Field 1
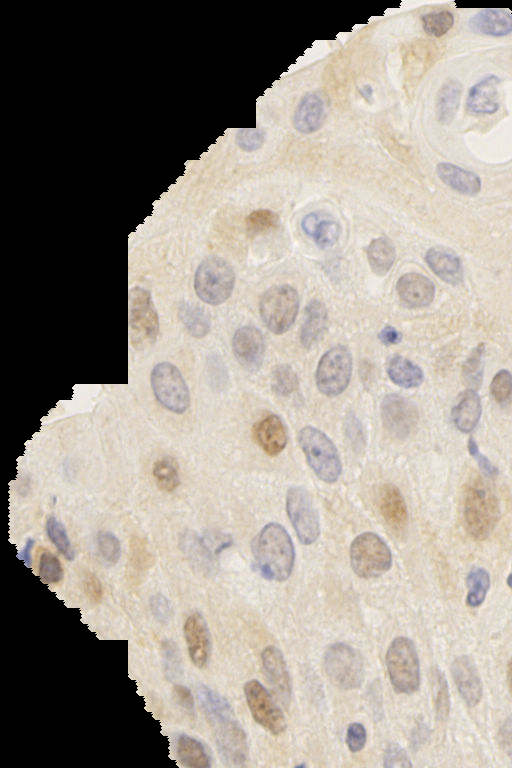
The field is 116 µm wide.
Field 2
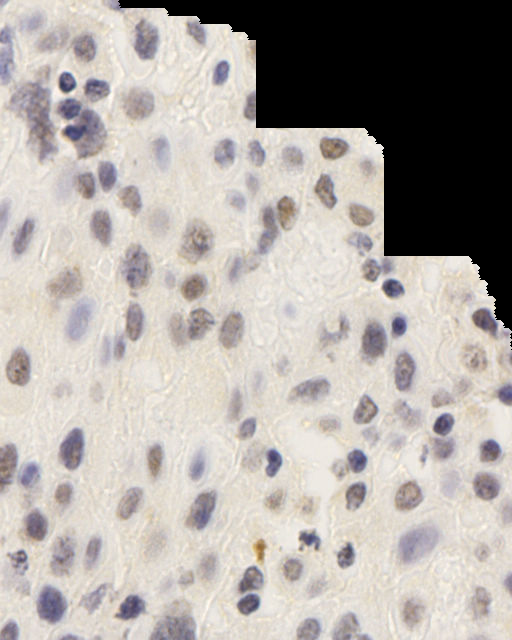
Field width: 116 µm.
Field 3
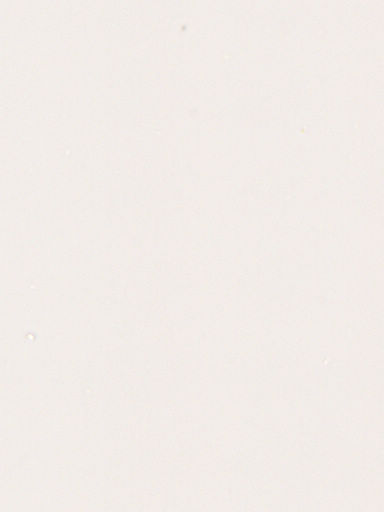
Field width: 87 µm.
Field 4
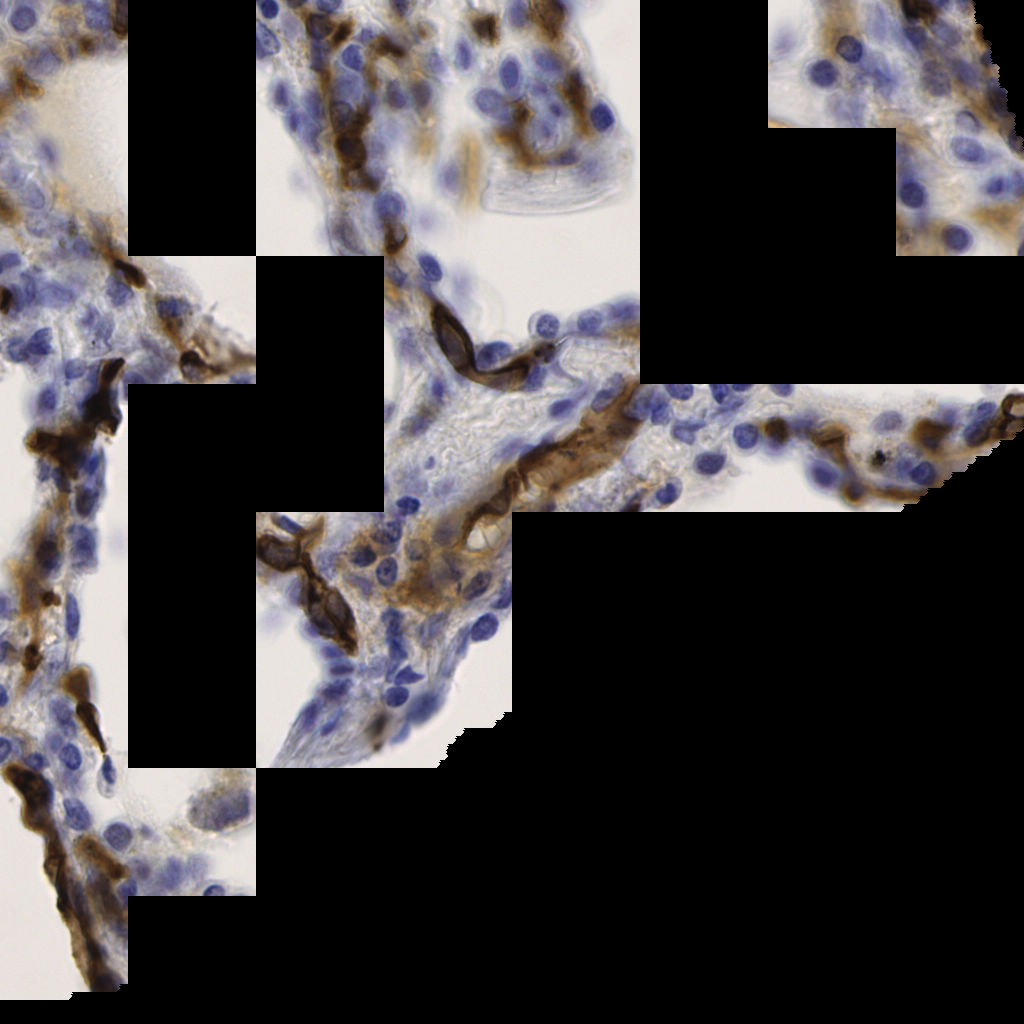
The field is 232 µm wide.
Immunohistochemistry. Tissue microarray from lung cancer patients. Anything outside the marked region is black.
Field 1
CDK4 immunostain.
{"tissue": "tumor"}
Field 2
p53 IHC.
{"tissue": "tumor"}
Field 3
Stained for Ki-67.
{"tissue": "background"}
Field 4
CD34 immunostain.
{"tissue": "alveoli"}